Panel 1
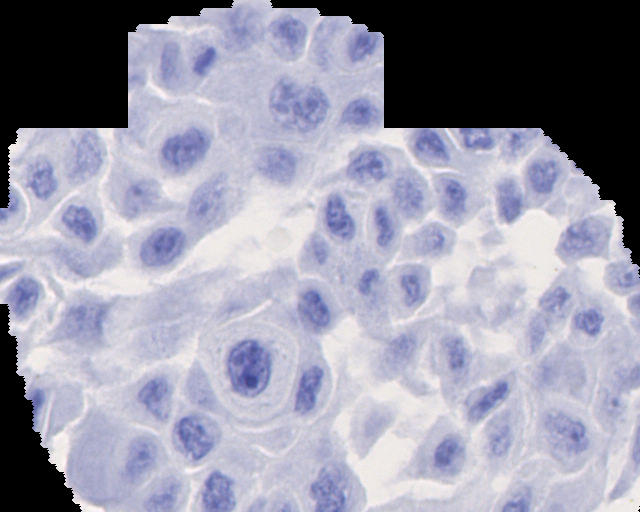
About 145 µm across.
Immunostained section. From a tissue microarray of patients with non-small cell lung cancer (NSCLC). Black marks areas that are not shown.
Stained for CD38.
{"tissue": "tumor"}
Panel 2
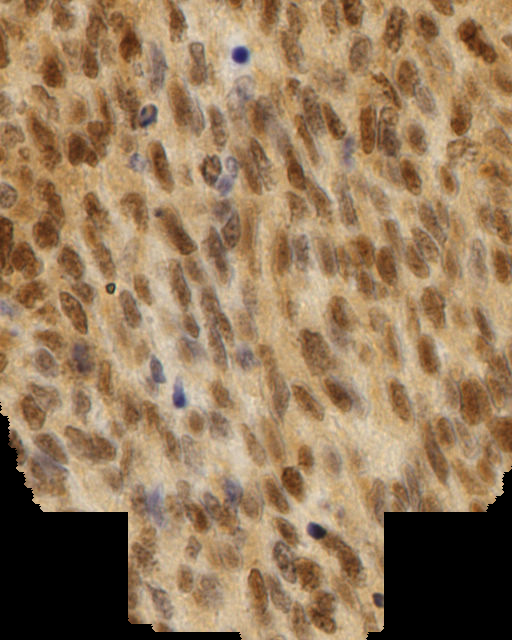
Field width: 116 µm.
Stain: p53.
{"tissue": "tumor"}
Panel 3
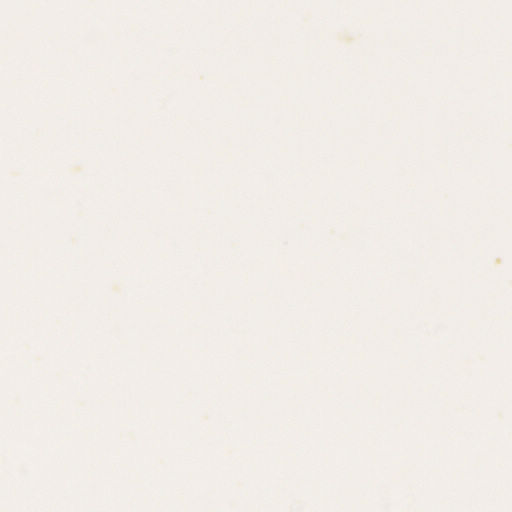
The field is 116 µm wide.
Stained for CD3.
{"tissue": "background"}